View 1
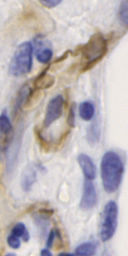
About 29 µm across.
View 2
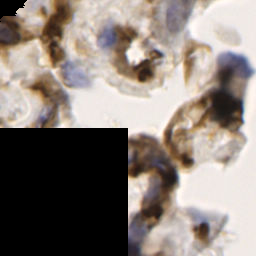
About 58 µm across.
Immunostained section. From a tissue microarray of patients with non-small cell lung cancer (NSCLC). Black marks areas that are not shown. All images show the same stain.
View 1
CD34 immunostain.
The region was marked as alveolar tissue.
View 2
Predominantly alveolar tissue.